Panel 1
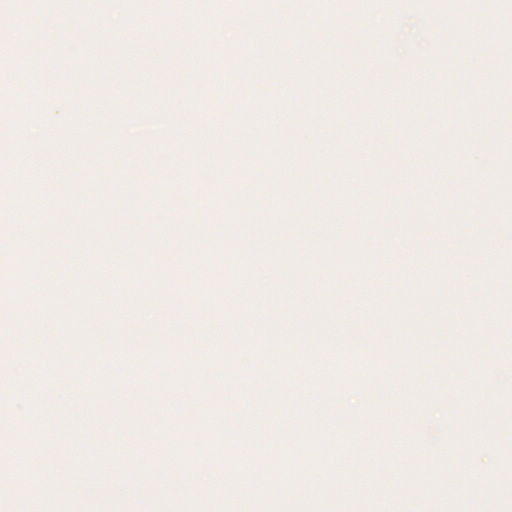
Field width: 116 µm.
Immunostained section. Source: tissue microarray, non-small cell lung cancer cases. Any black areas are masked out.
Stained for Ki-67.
{"tissue": "background"}
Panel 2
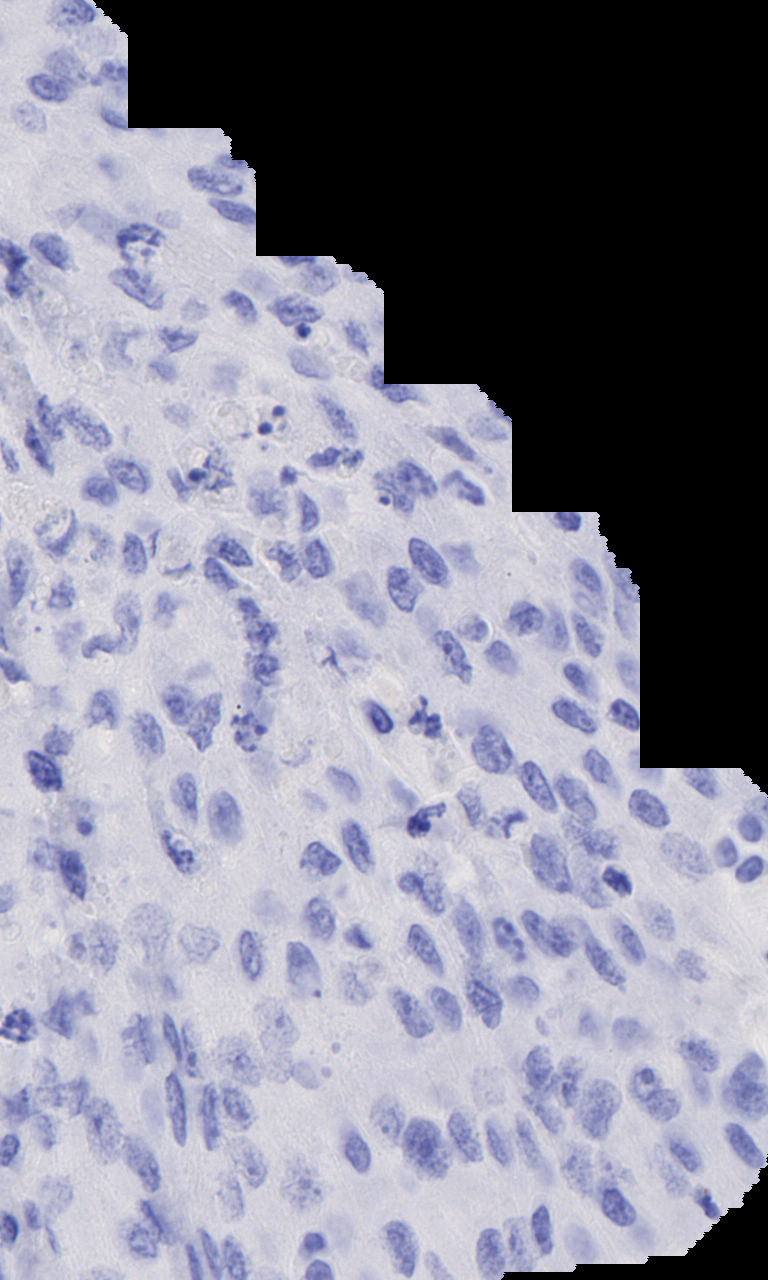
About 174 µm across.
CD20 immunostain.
{"tissue": "tumor"}
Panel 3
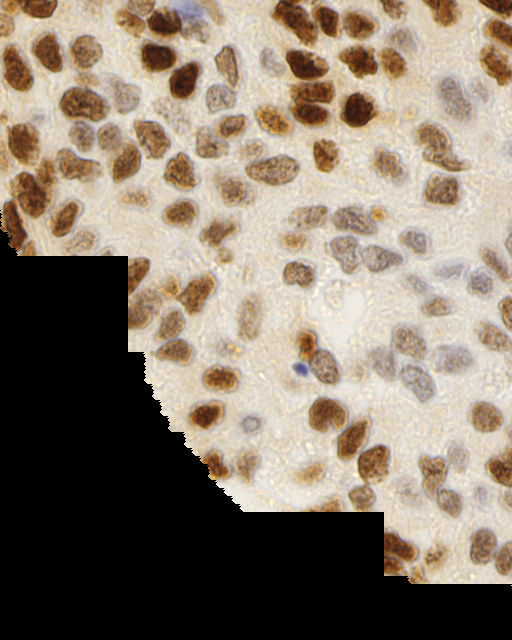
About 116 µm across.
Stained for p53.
{"tissue": "tumor"}